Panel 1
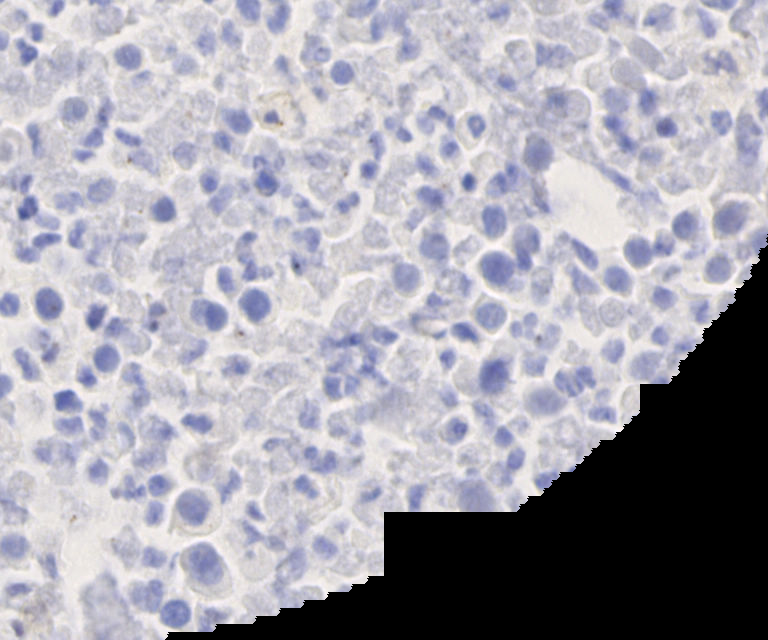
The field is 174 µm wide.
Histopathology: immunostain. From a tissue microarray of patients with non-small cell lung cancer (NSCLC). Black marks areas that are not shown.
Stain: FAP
Tissue: tumor
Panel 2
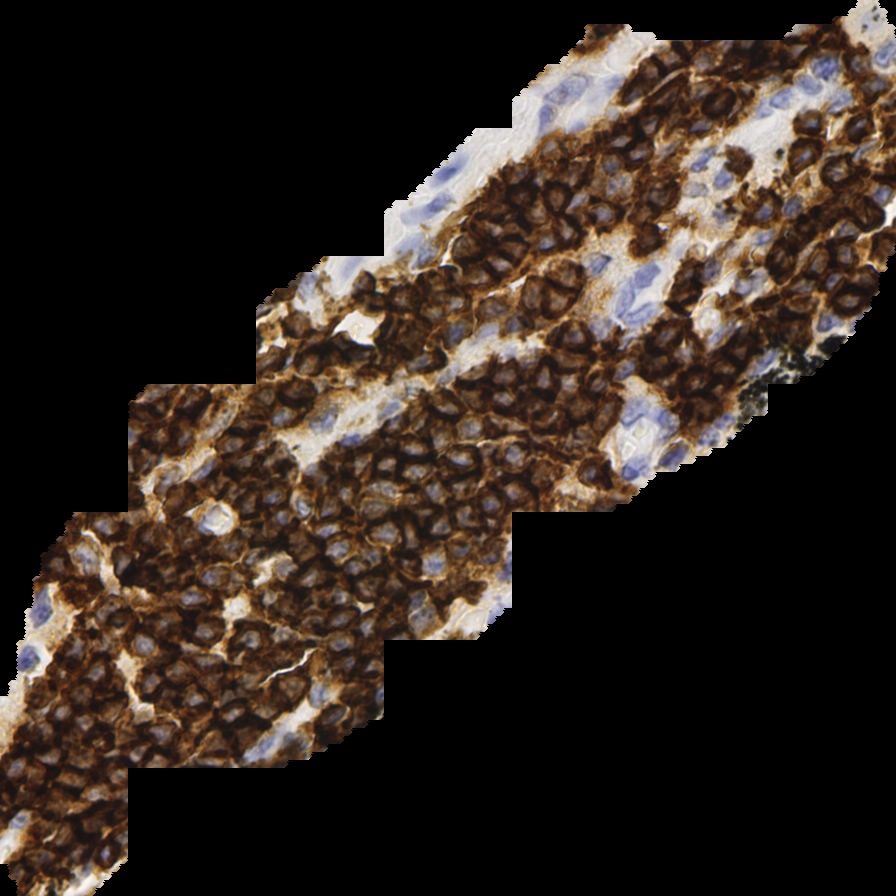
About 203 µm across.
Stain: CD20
Tissue: immune cells
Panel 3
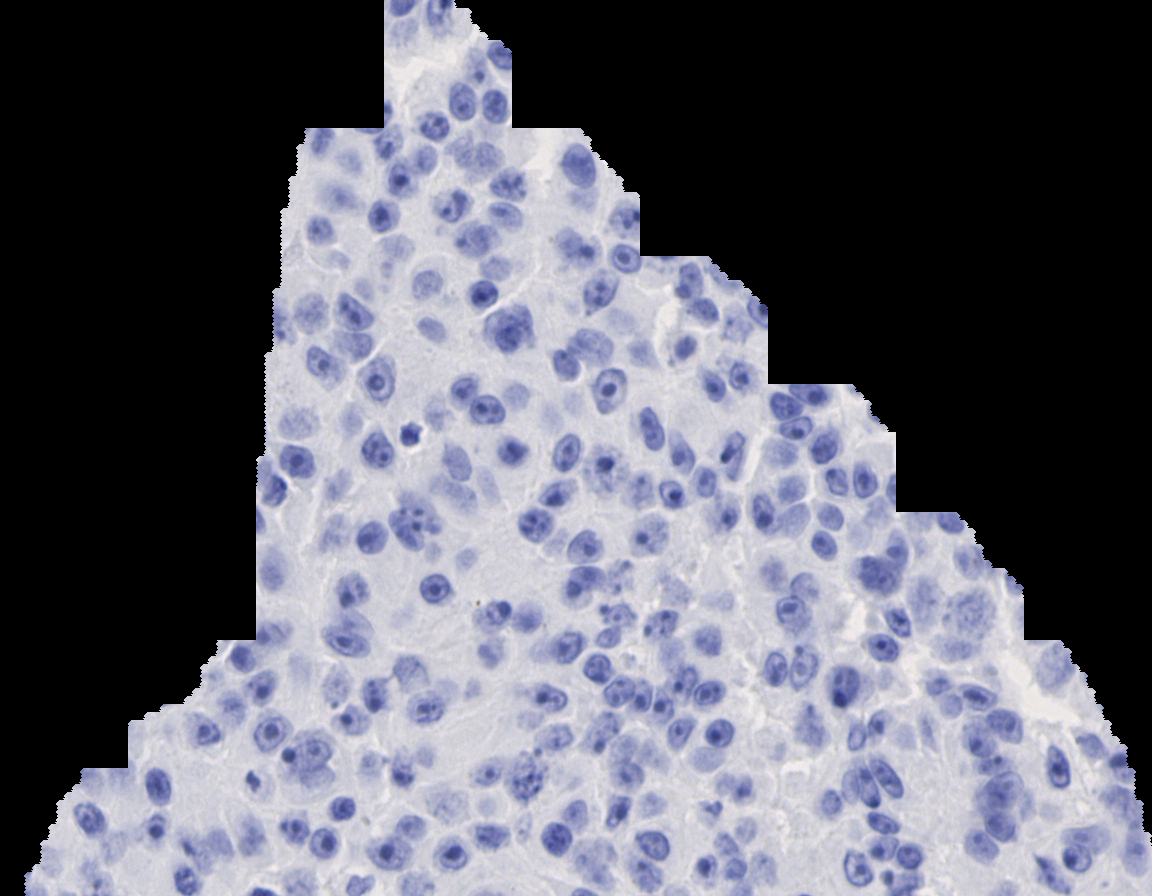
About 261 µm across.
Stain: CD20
Tissue: tumor
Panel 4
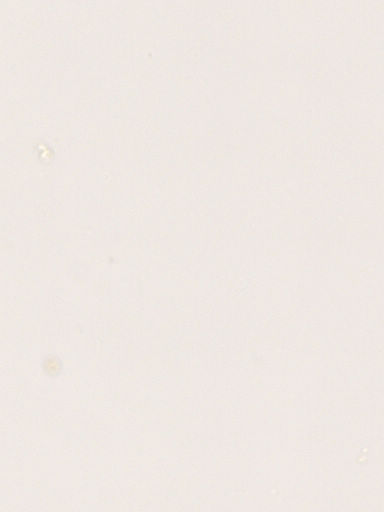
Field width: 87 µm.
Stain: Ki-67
Tissue: background